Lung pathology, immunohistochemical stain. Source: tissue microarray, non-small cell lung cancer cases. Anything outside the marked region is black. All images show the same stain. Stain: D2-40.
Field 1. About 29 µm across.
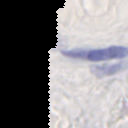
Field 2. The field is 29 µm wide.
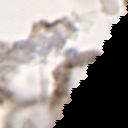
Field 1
Alveoli.
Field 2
The field consists mainly of alveoli.